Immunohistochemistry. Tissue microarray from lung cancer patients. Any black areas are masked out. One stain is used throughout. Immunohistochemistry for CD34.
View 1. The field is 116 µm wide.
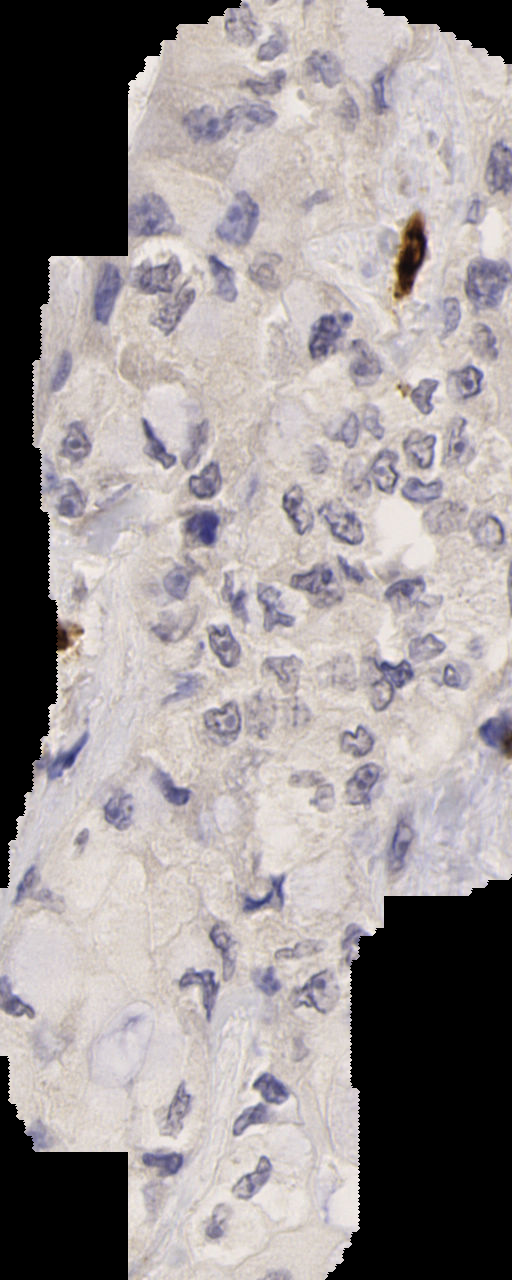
Tissue type: tumor.
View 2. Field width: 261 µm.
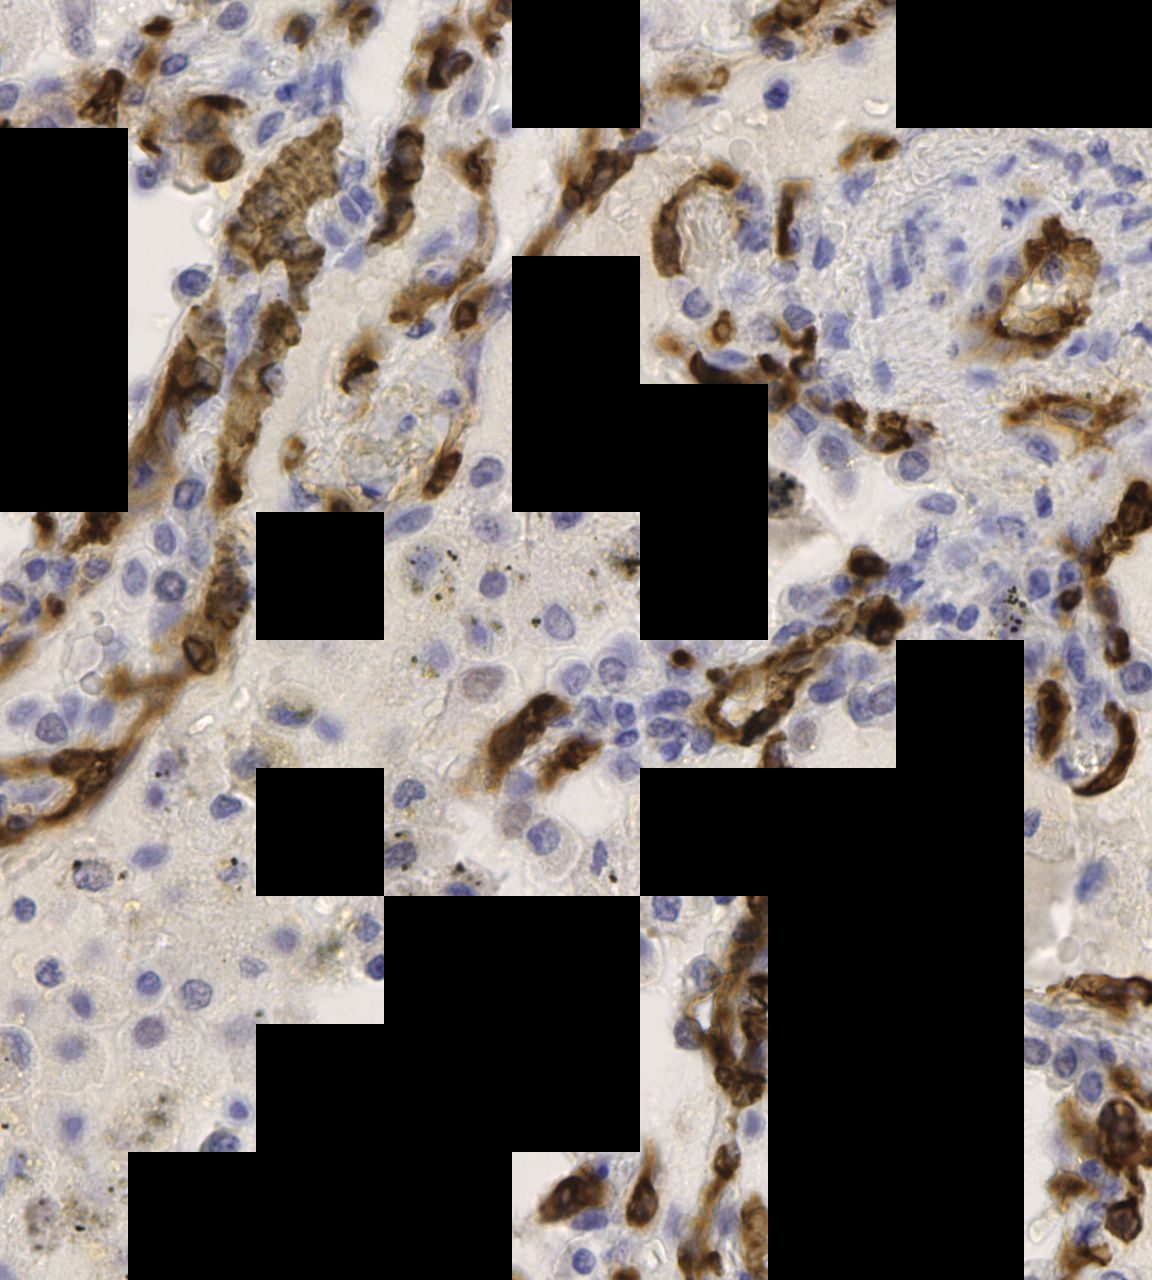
The region was marked as alveolar tissue.
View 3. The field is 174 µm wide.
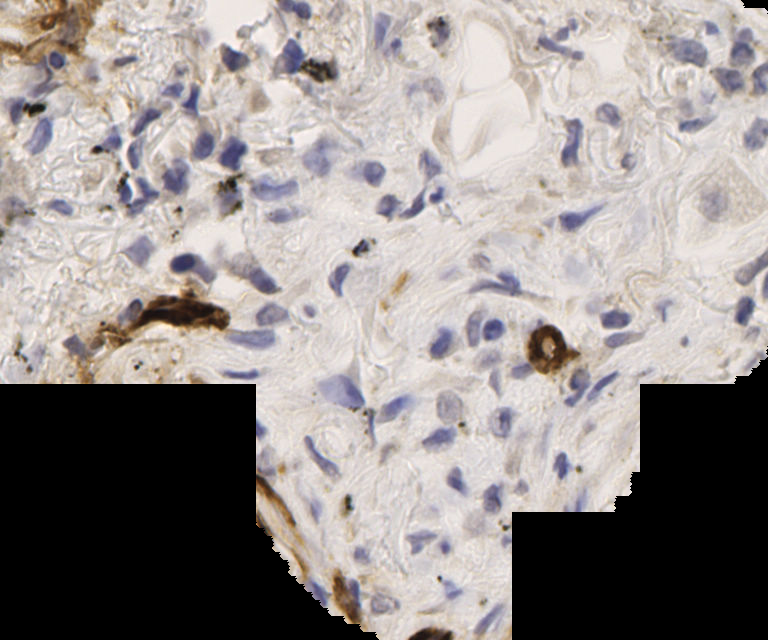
The field consists mainly of stromal tissue.